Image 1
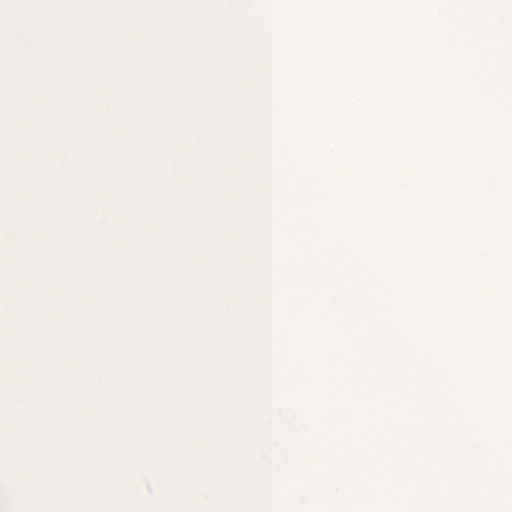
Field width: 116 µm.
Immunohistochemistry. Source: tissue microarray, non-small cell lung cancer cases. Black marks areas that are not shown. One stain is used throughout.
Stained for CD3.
Background.
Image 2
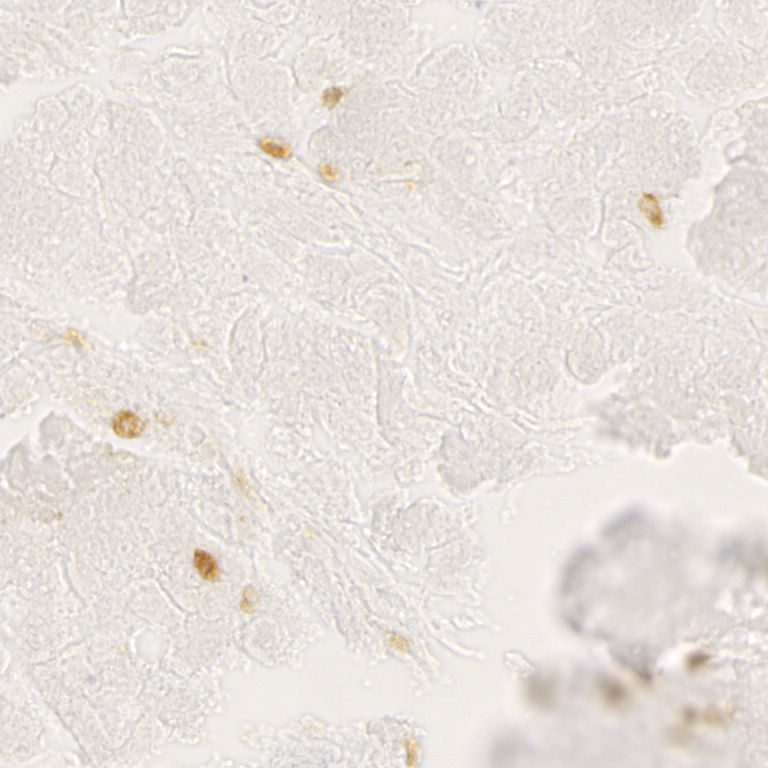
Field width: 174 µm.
The region was marked as necrotic tissue.
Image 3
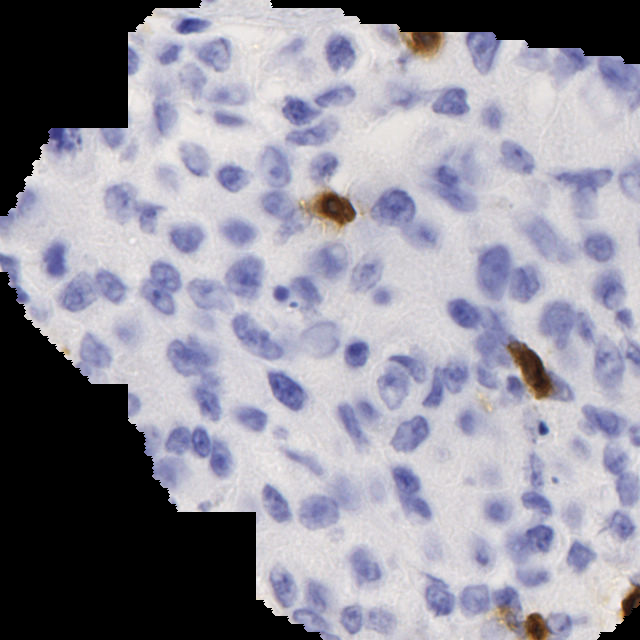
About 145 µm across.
Tumor.
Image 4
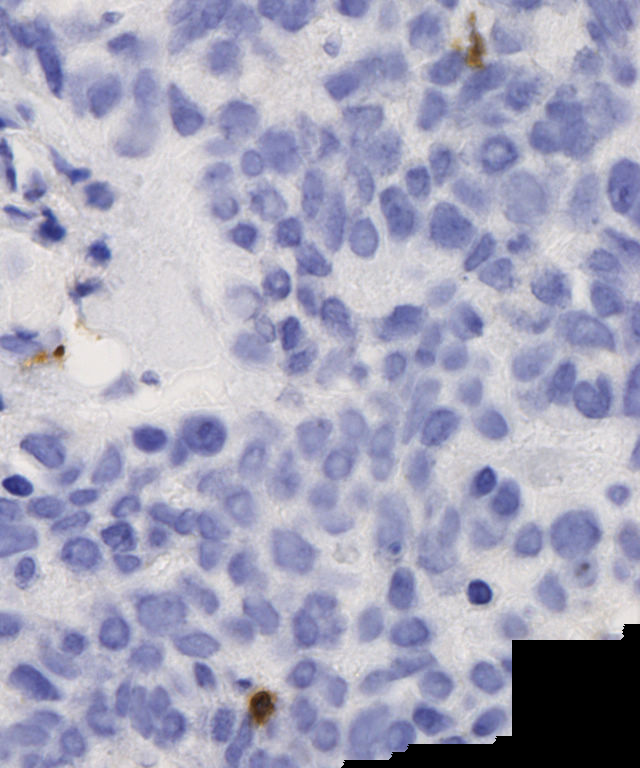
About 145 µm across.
This field shows tumor.